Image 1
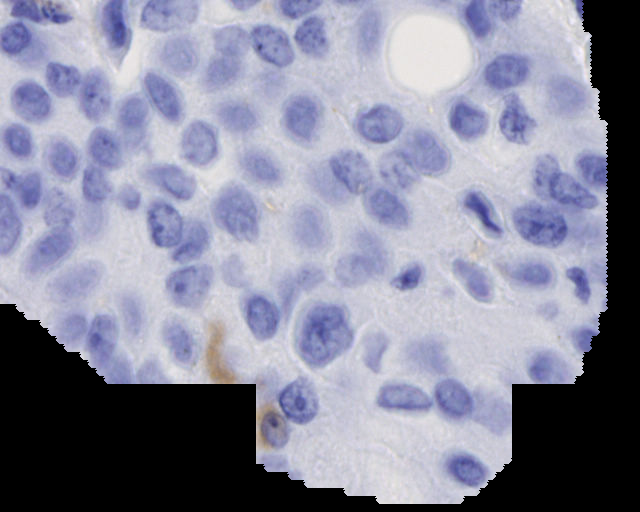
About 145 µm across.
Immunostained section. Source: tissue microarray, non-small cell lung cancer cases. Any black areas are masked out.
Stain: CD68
Tissue: tumor
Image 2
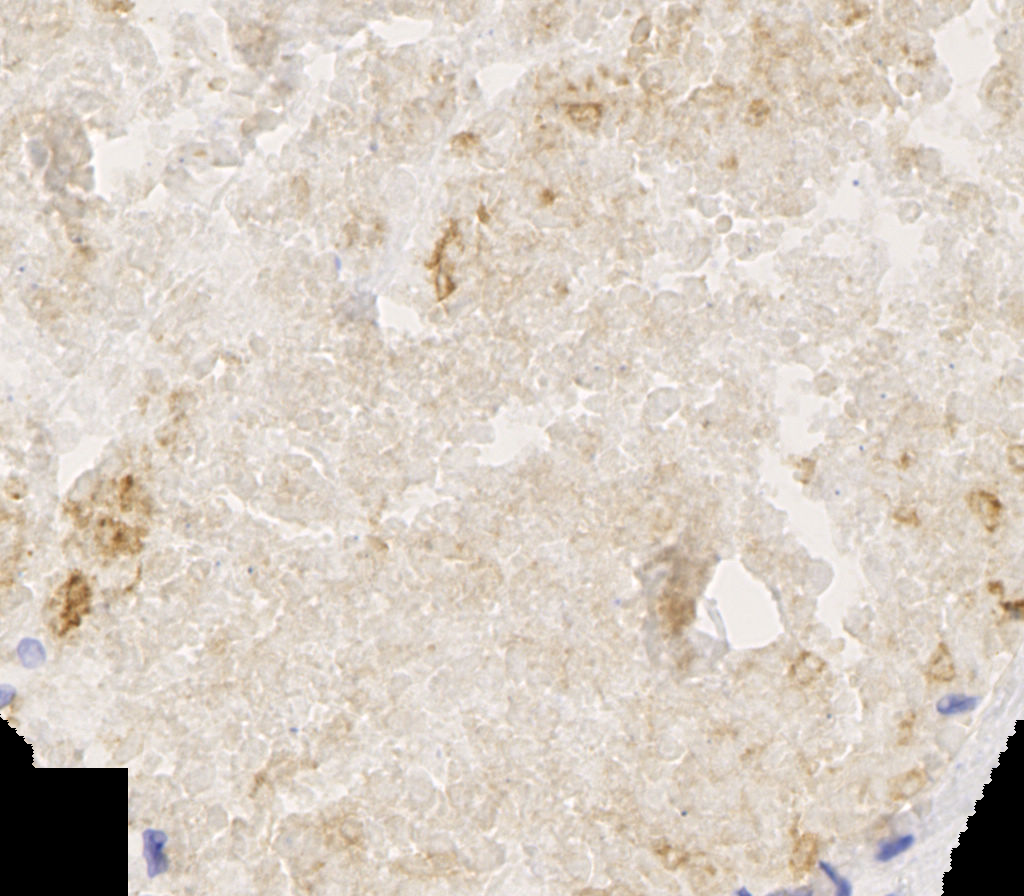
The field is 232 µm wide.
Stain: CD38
Tissue: necrosis